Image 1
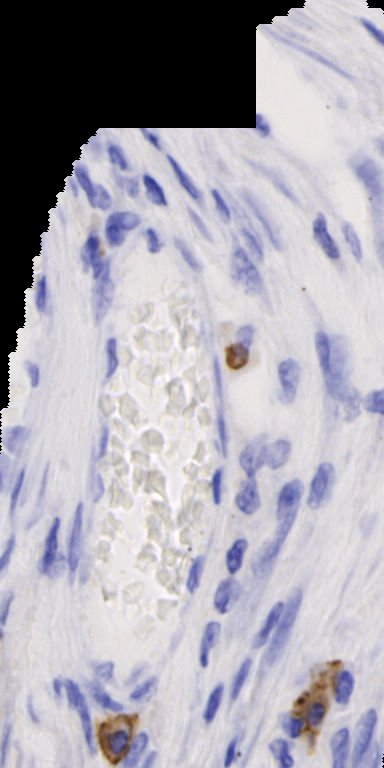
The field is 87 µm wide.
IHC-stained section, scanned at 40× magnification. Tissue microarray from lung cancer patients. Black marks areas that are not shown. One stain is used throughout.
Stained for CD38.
Predominantly stromal tissue.
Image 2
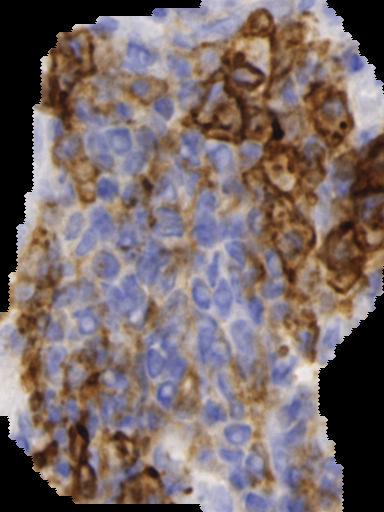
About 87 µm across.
This field shows immune cells.
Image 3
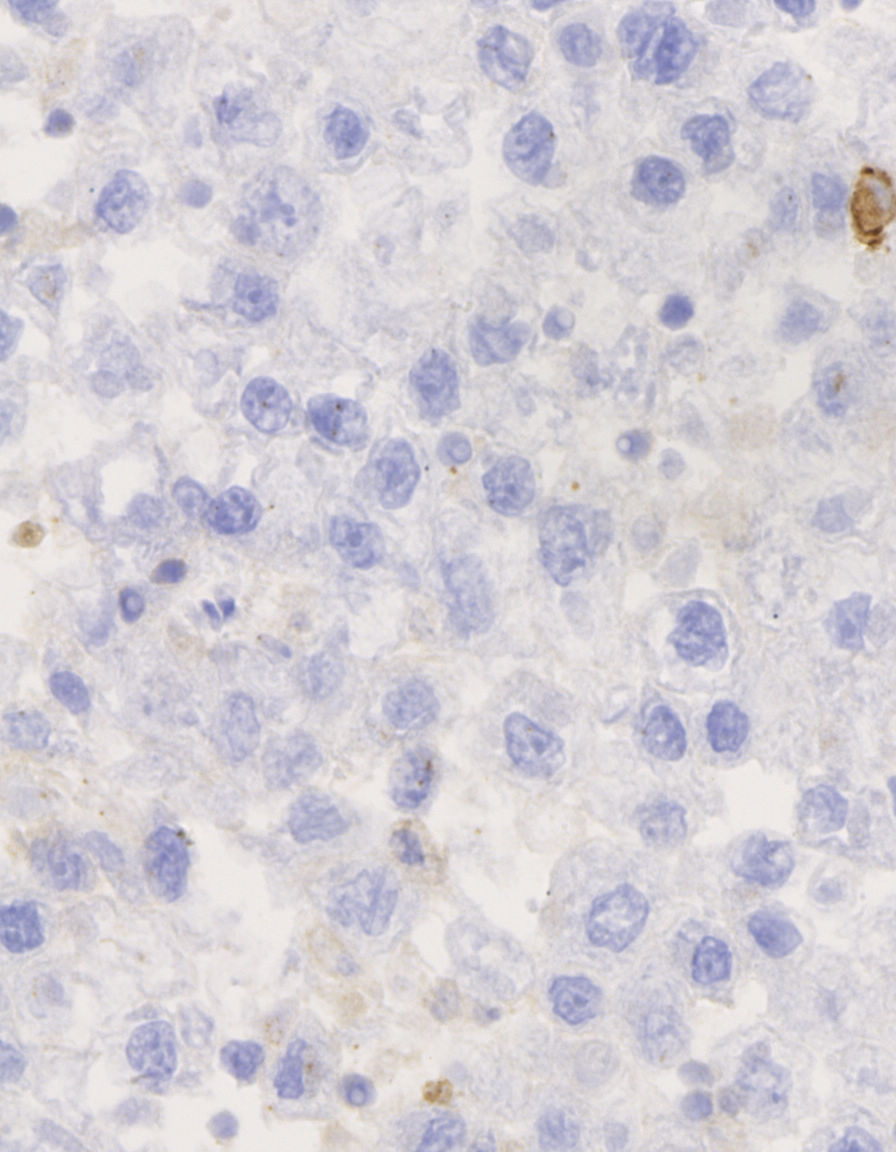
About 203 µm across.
The field consists mainly of tumor.